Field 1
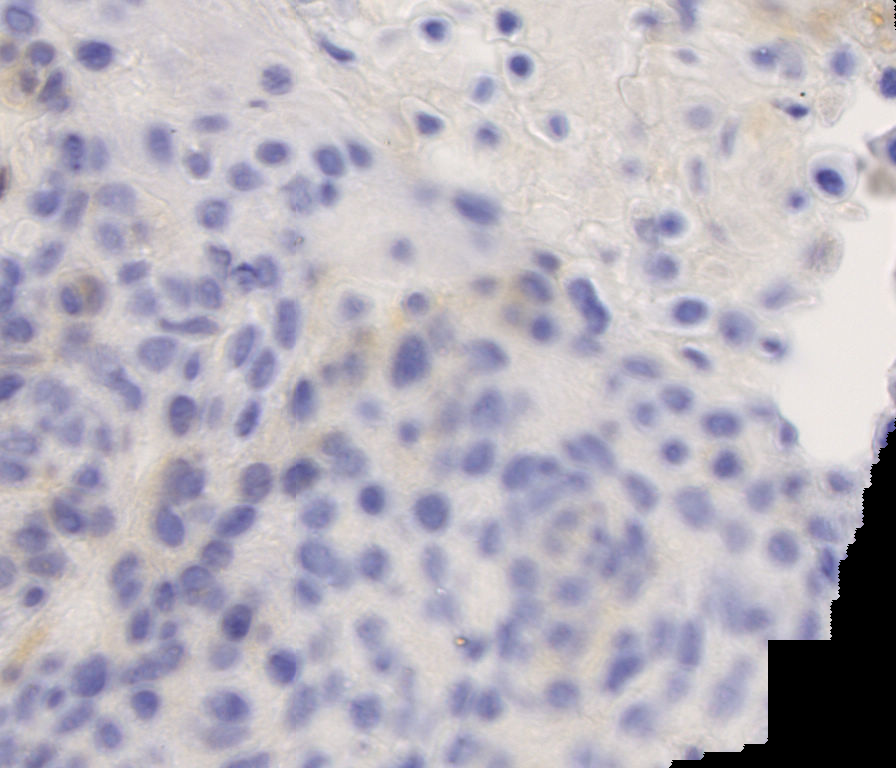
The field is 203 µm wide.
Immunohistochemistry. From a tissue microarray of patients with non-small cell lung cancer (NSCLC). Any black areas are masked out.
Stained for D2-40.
The field consists mainly of tumor.
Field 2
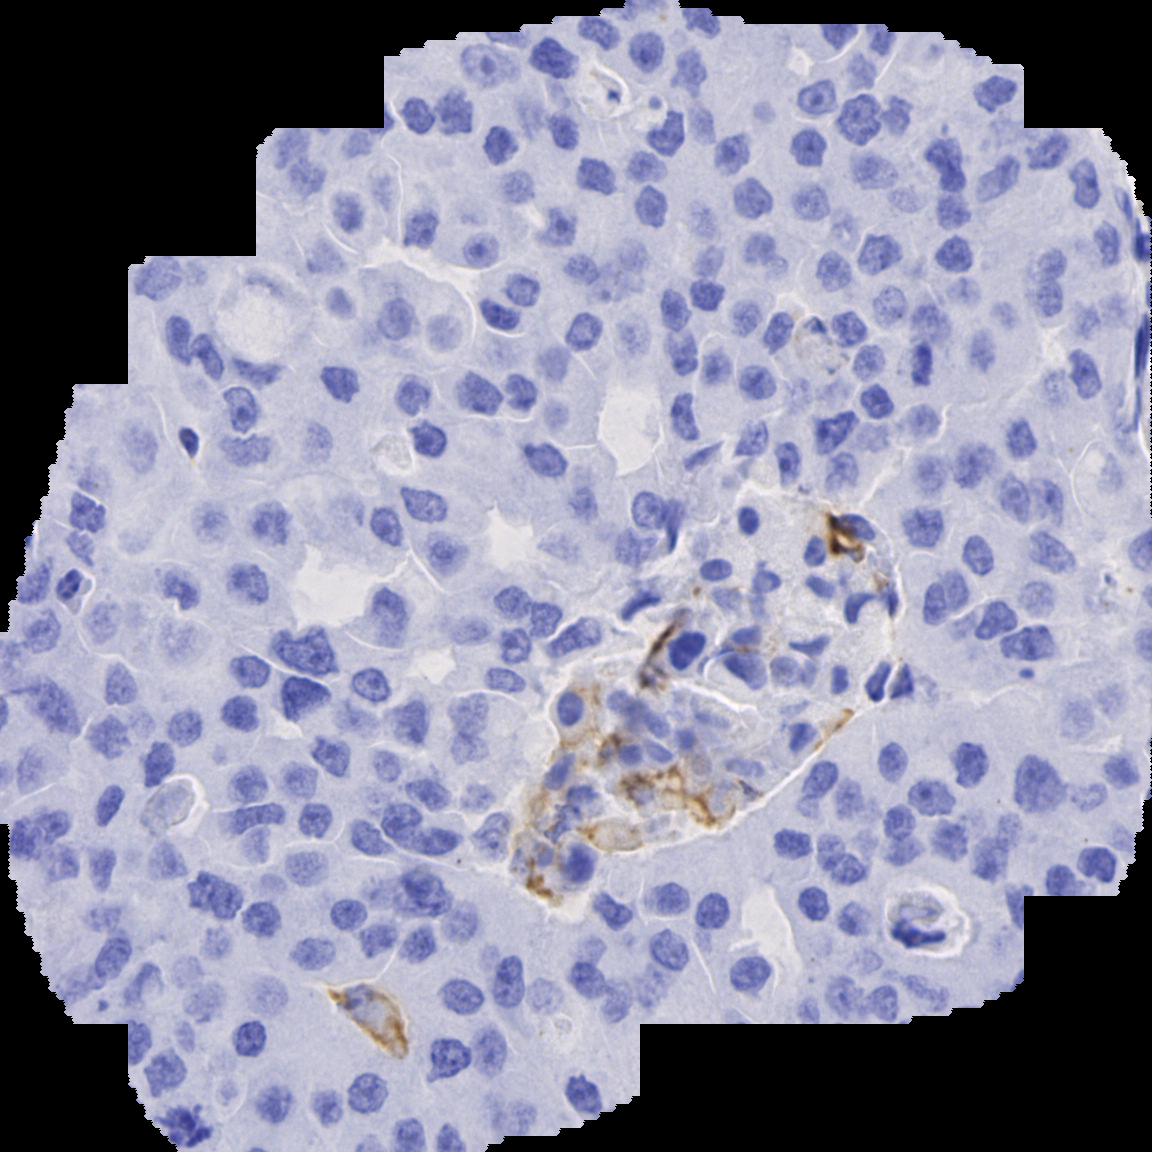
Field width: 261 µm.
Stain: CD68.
The field consists mainly of tumor.
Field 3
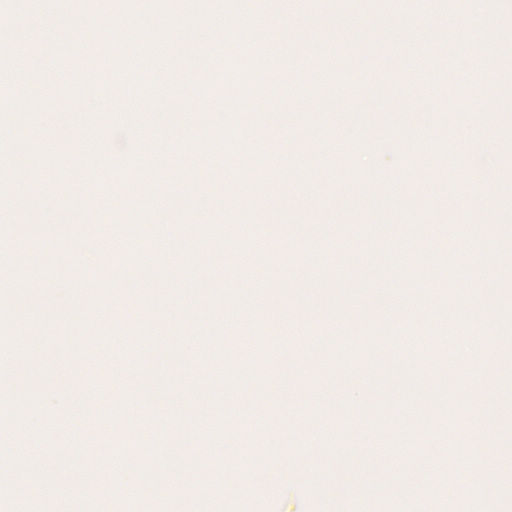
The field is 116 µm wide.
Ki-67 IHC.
Tissue type: background.